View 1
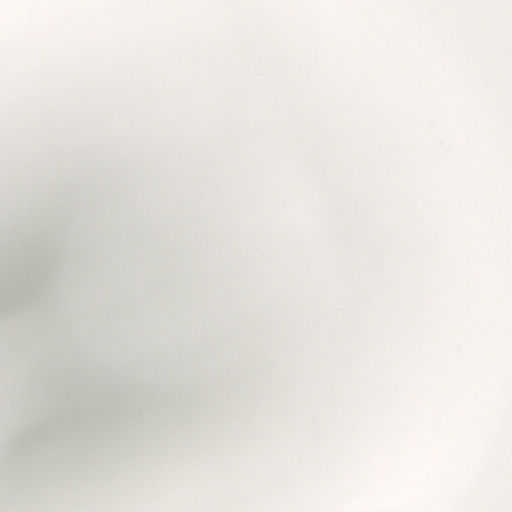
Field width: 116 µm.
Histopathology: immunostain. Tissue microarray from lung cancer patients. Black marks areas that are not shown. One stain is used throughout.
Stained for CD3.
Tissue type: background.
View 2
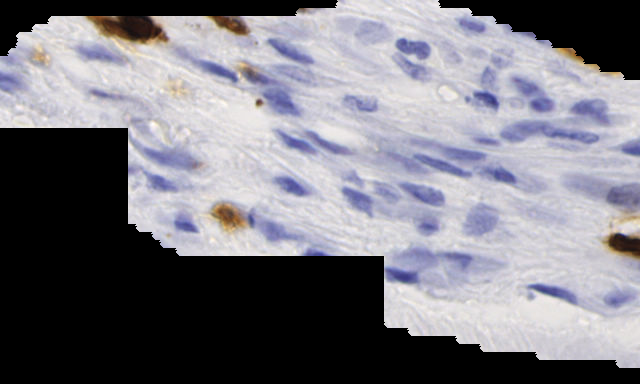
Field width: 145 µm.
Stroma.
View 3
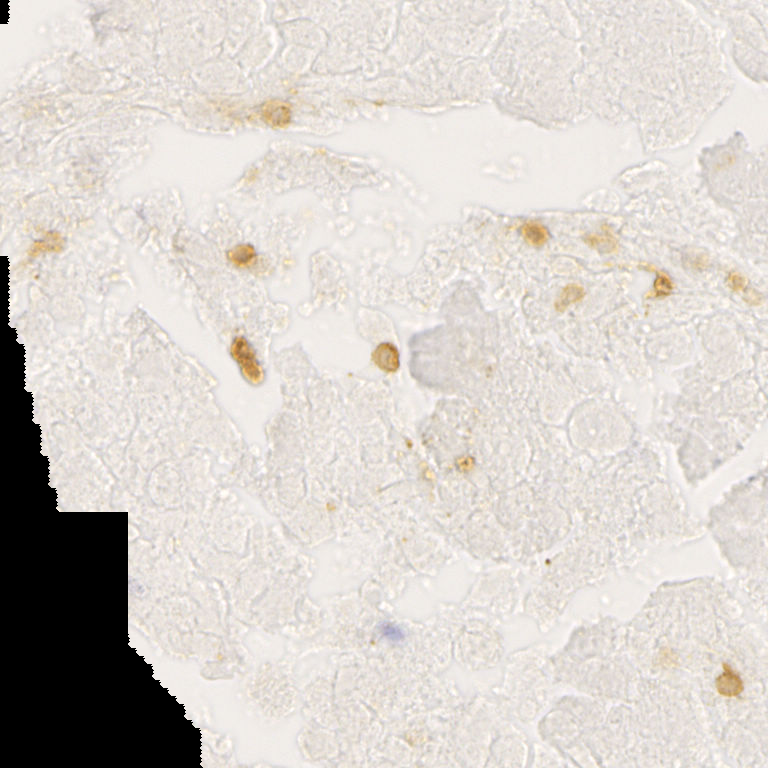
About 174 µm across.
Tissue type: necrosis.
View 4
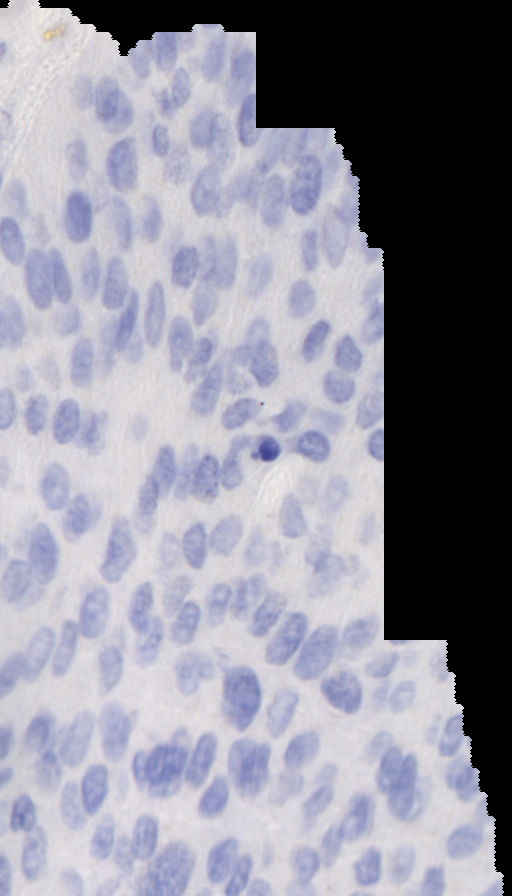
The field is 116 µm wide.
Tumor.